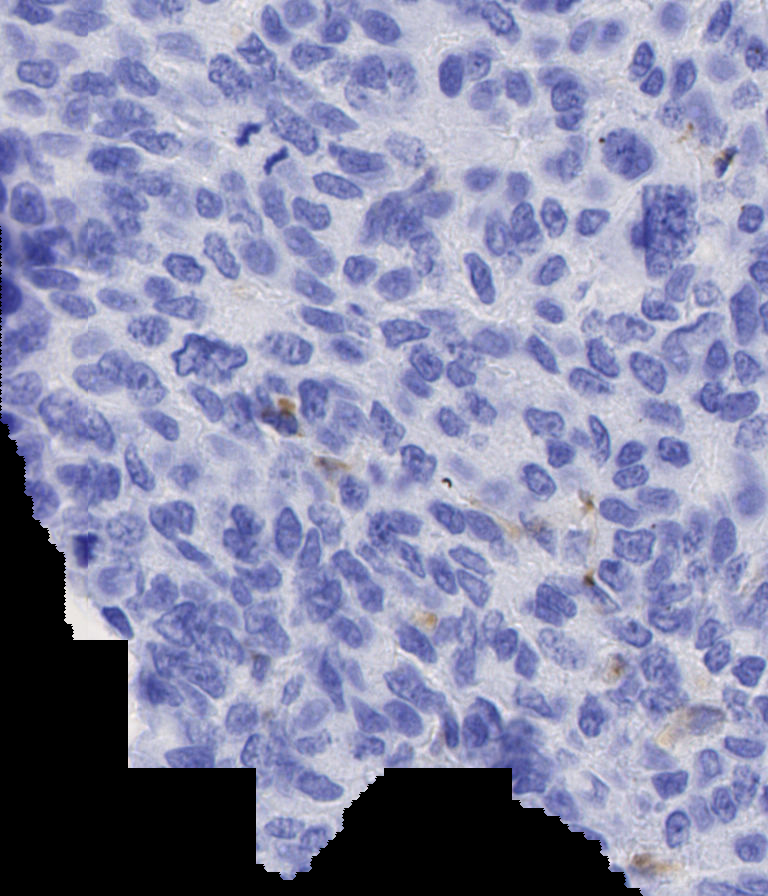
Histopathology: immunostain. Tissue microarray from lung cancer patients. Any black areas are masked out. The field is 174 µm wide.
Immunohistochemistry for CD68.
Tumor.